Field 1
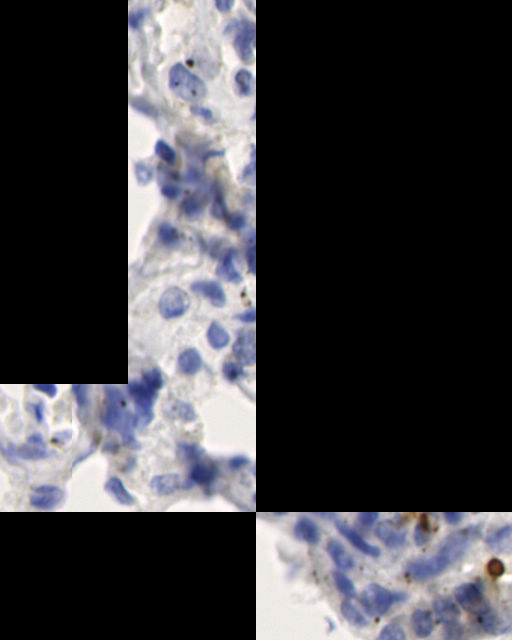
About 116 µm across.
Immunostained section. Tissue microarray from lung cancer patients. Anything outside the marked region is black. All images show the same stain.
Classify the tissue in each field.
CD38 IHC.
Alveolar tissue.
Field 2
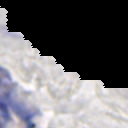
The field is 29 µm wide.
Alveolar tissue.
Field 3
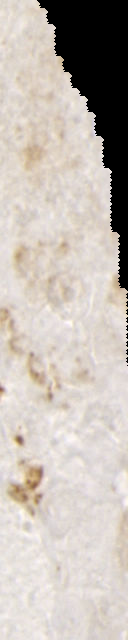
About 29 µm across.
Necrotic tissue.
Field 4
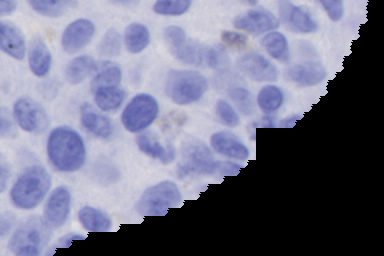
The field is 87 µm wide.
Tumor tissue.
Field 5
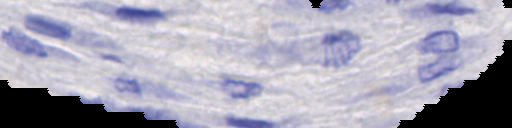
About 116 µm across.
Stromal tissue.
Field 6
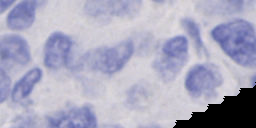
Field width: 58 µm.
Tumor tissue.